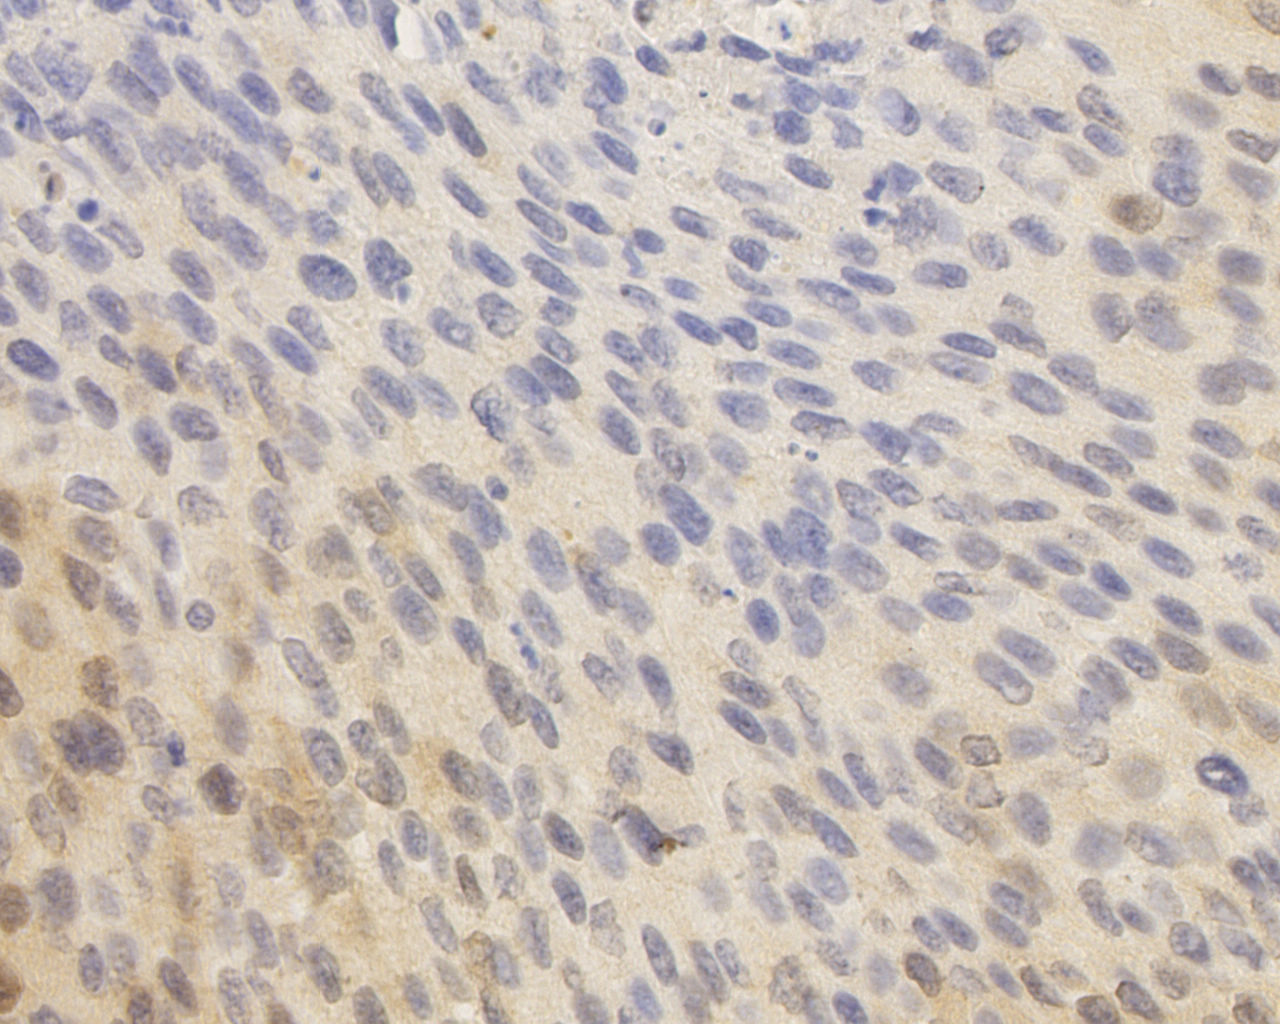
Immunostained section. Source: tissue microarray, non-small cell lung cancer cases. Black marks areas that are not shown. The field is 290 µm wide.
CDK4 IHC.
This field shows tumor cells.